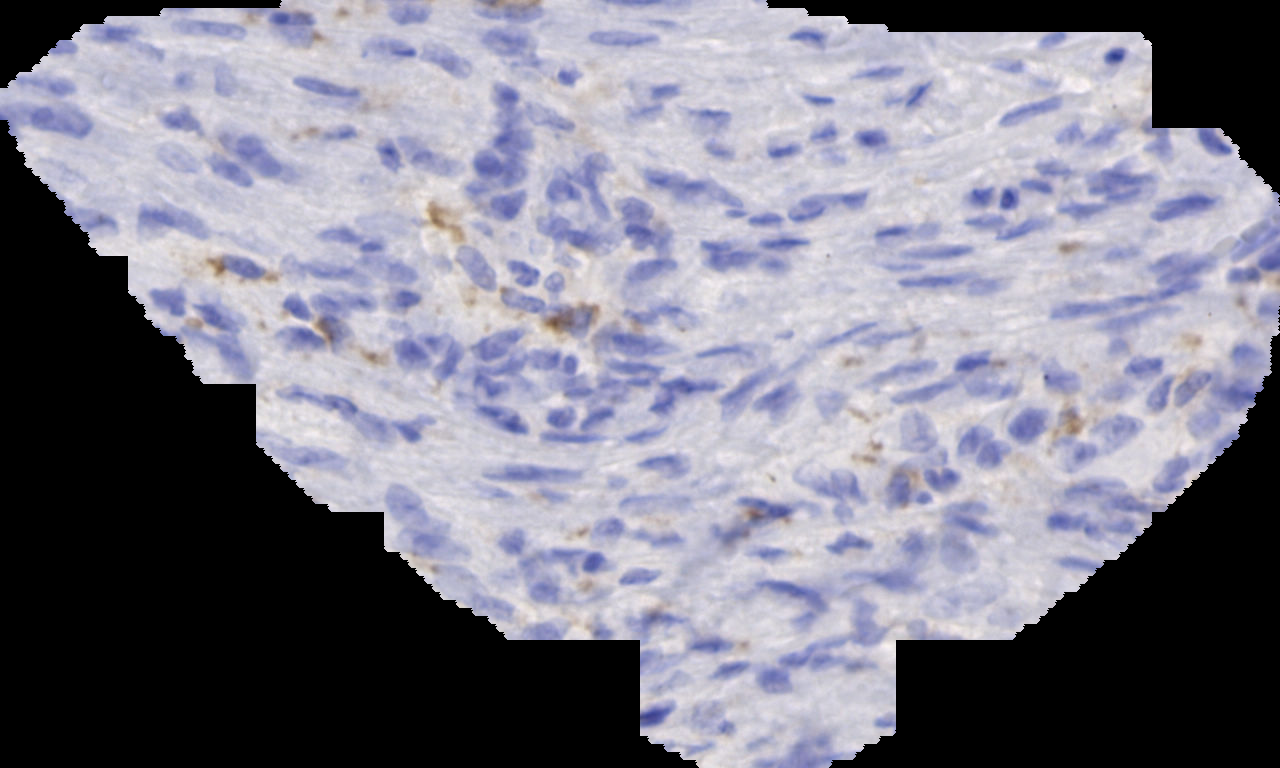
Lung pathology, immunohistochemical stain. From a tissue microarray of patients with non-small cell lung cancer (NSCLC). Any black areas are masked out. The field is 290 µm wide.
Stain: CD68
Tissue: stroma